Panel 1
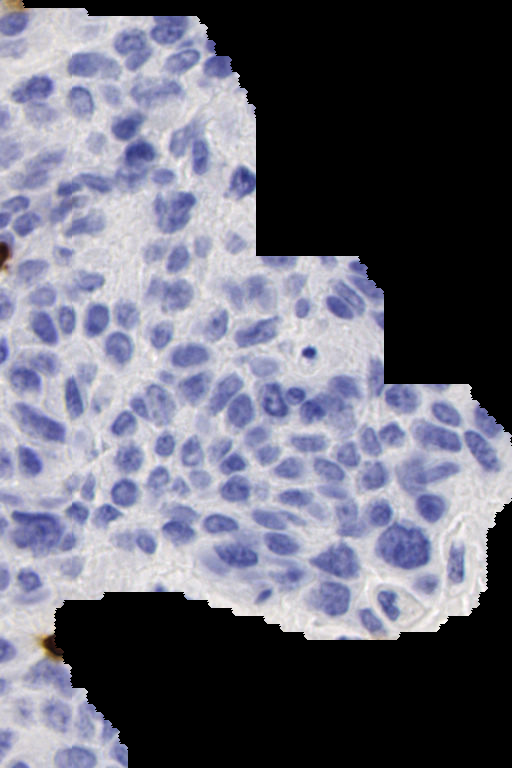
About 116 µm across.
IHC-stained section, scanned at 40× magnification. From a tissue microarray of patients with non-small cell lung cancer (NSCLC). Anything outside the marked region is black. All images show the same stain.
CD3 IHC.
This field shows tumor.
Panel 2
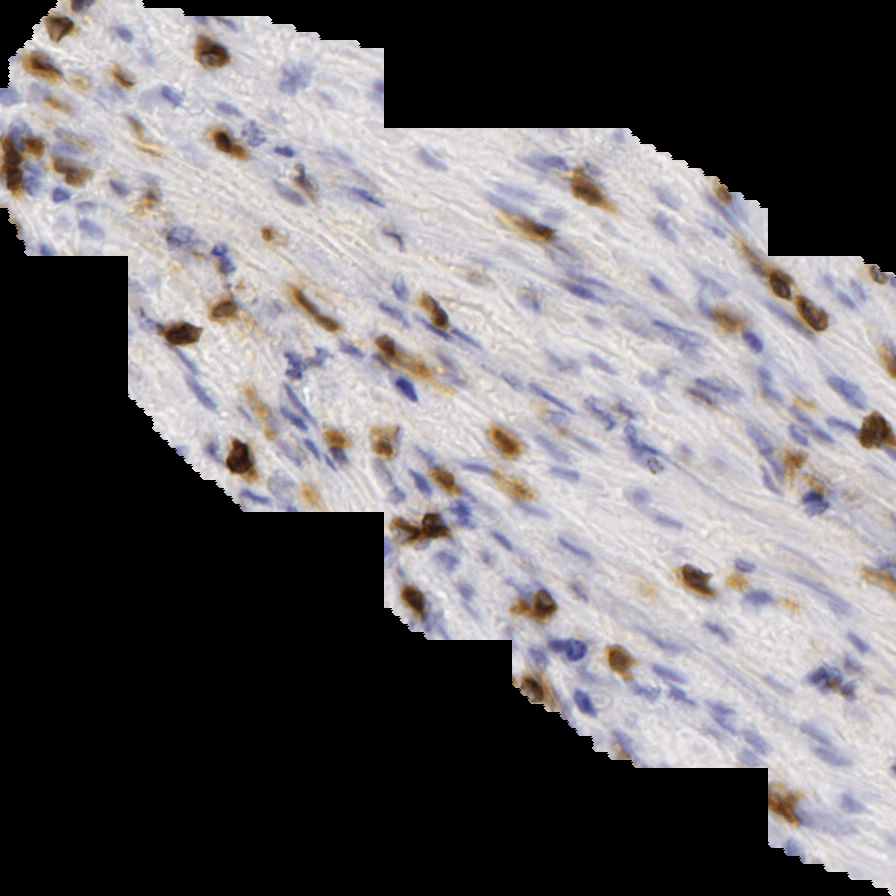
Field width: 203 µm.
The field consists mainly of stromal tissue.